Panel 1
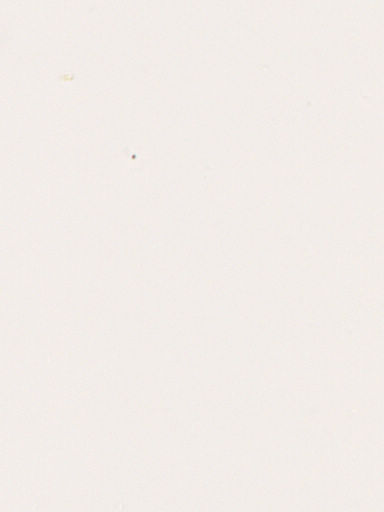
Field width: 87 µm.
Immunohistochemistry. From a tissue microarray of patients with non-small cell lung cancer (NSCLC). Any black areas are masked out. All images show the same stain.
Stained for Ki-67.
{"tissue": "background"}
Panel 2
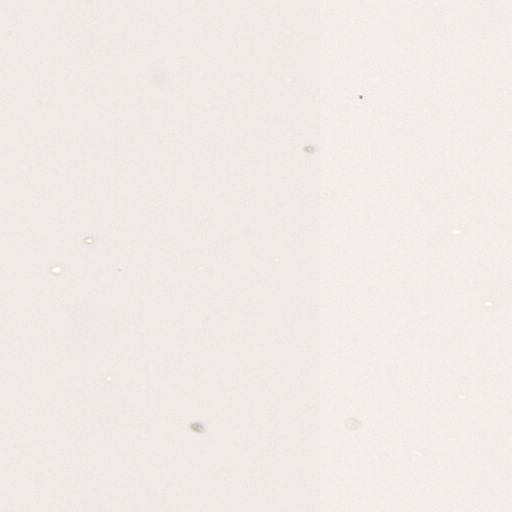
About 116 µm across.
{"tissue": "background"}
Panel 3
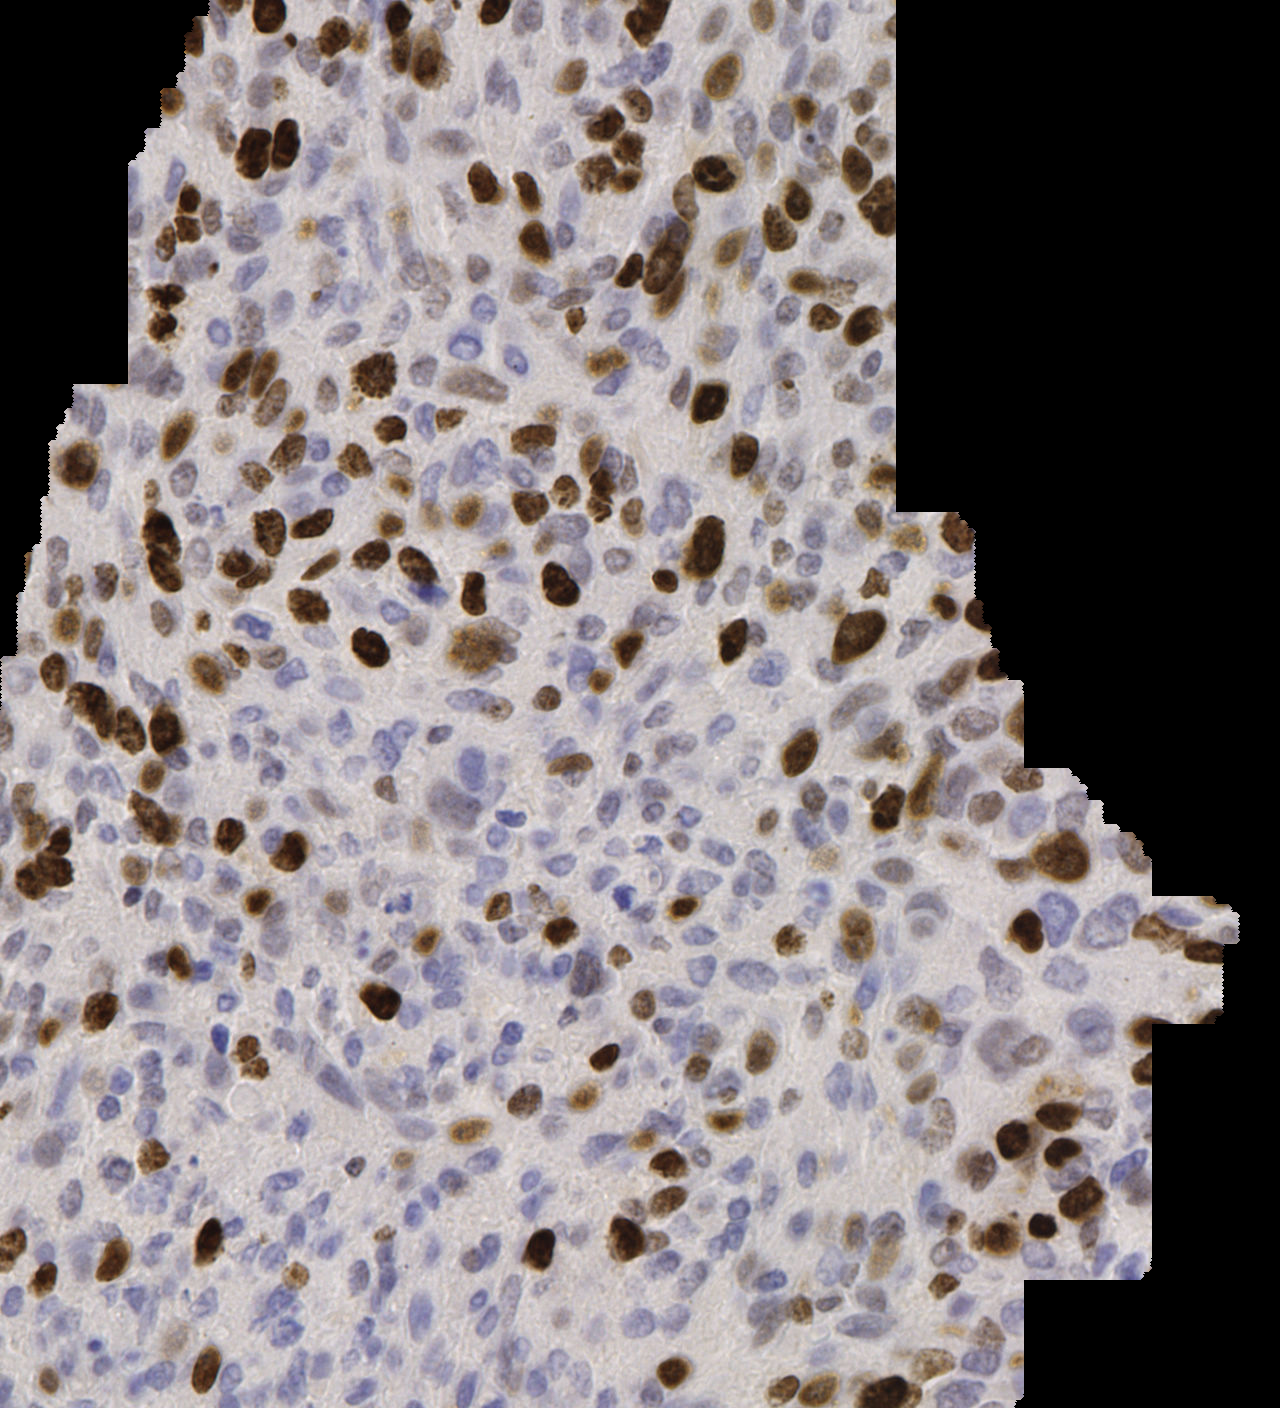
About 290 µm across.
{"tissue": "tumor"}